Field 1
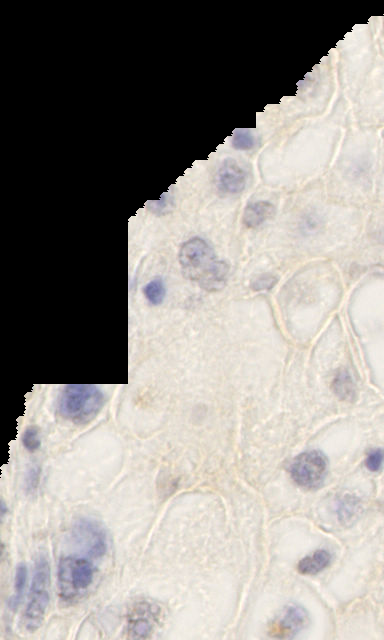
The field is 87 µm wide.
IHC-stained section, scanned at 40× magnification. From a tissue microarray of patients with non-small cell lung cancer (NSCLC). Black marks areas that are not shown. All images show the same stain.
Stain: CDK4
Tissue: tumor
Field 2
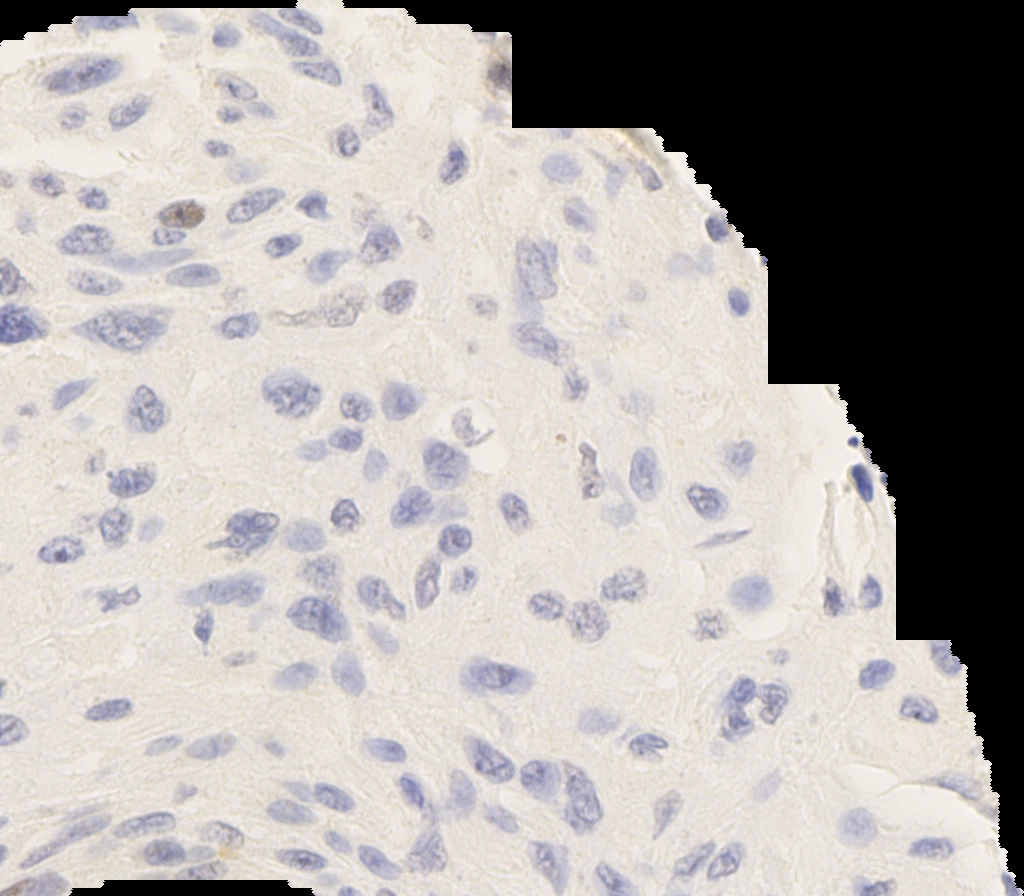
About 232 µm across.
Tissue: tumor
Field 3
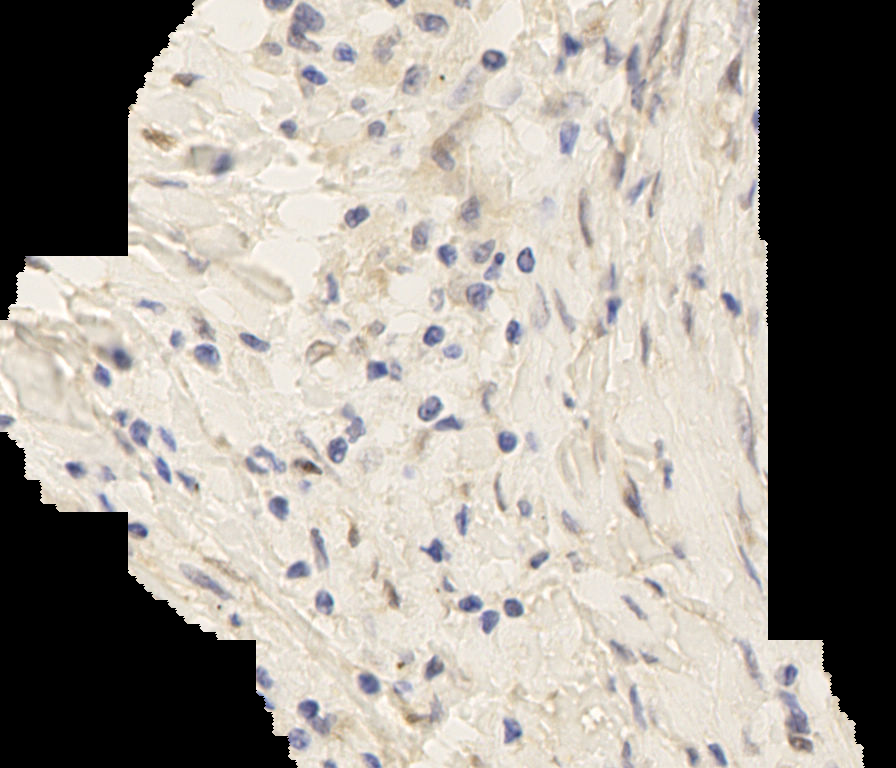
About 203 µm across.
Tissue: stroma